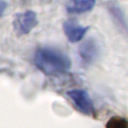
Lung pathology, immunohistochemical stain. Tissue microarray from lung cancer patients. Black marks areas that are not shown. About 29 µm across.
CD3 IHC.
{"tissue": "alveoli"}